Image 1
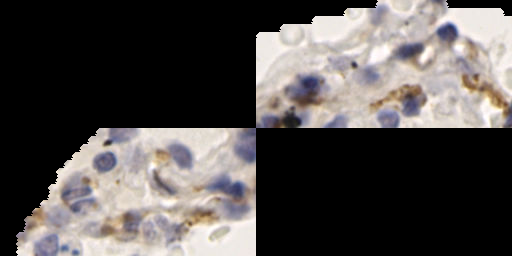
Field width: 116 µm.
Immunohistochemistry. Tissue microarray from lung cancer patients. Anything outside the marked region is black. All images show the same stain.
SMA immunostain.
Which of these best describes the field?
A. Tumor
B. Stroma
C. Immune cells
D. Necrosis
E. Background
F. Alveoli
F. Alveoli
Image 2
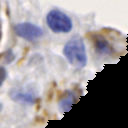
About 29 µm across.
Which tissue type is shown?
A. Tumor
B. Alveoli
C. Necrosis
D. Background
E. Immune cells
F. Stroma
B. Alveoli